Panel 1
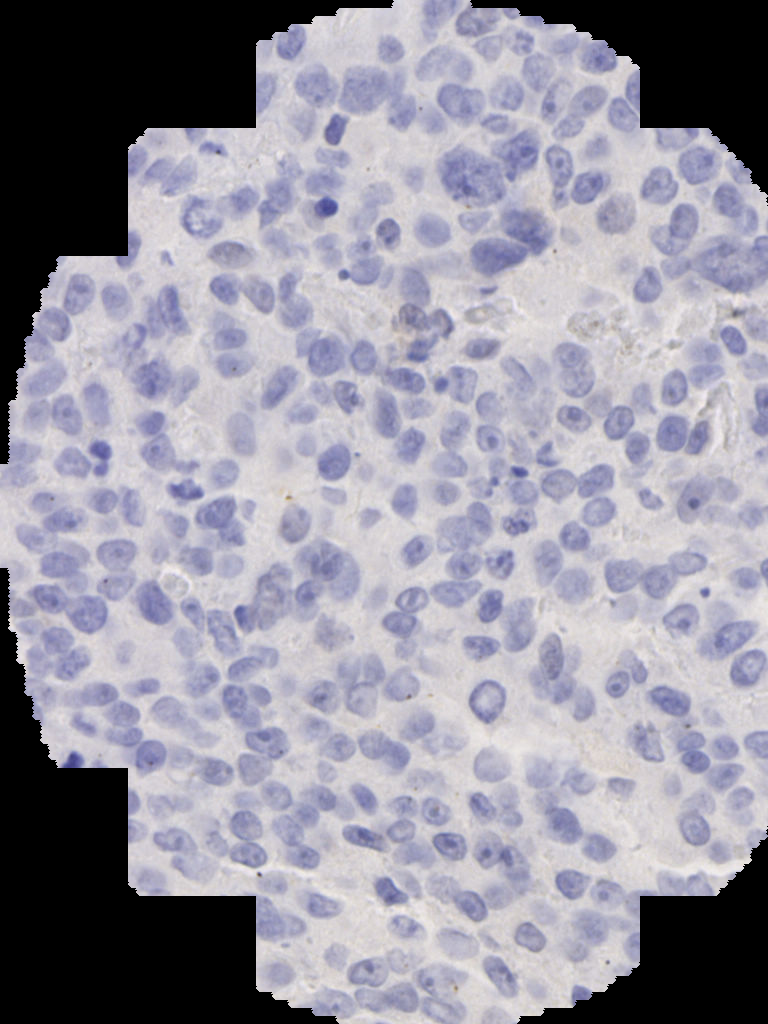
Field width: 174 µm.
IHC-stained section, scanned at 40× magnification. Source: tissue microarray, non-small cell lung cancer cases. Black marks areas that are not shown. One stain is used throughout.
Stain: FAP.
The field consists mainly of tumor cells.
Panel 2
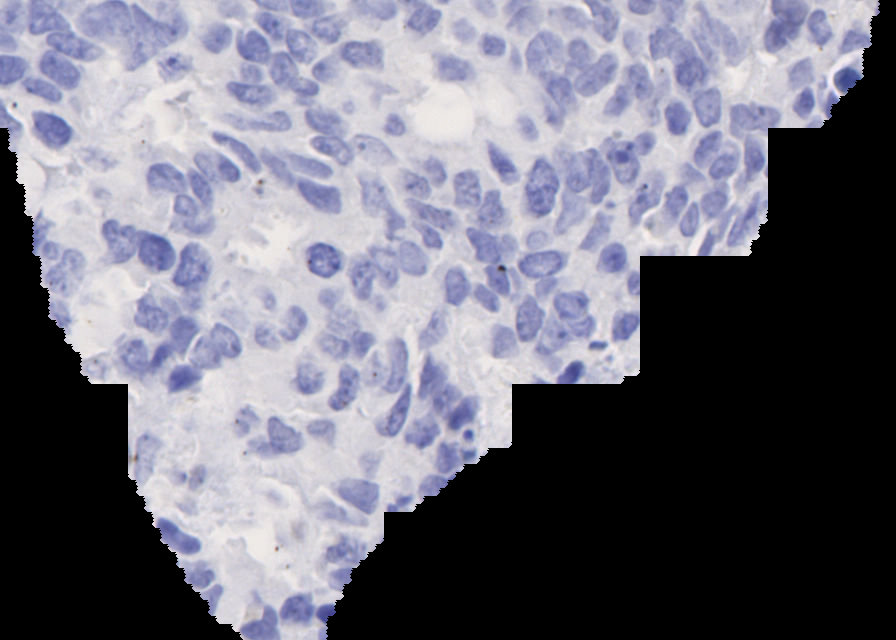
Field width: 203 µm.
Tissue type: tumor cells.
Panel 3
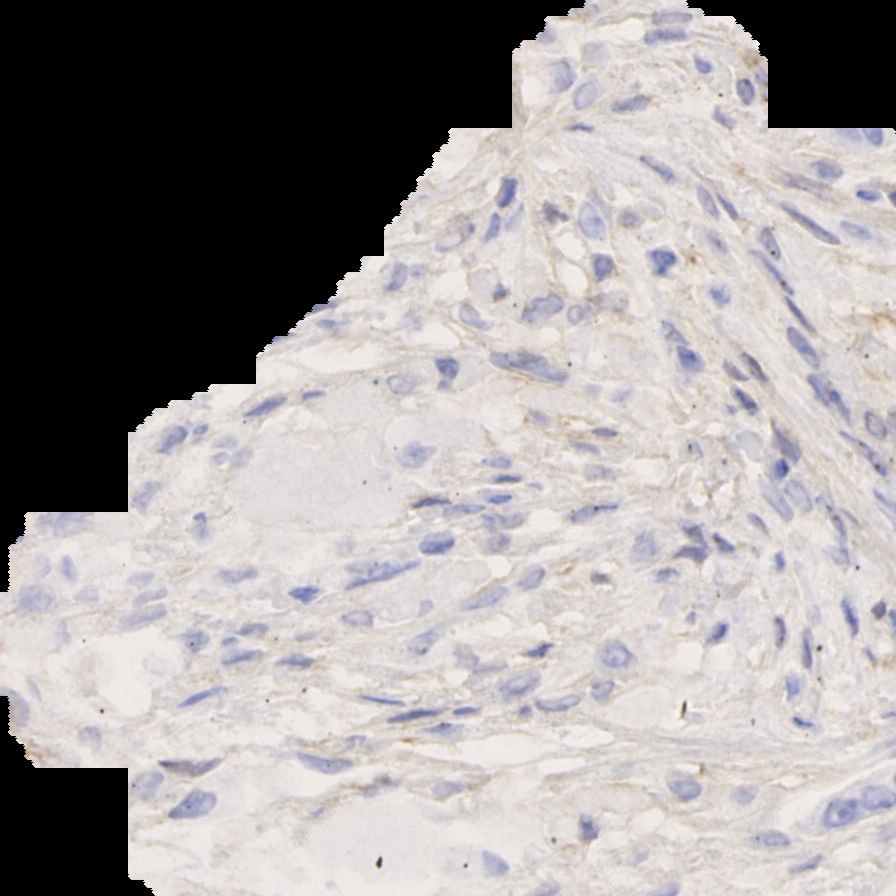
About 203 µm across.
Tissue type: stromal tissue.
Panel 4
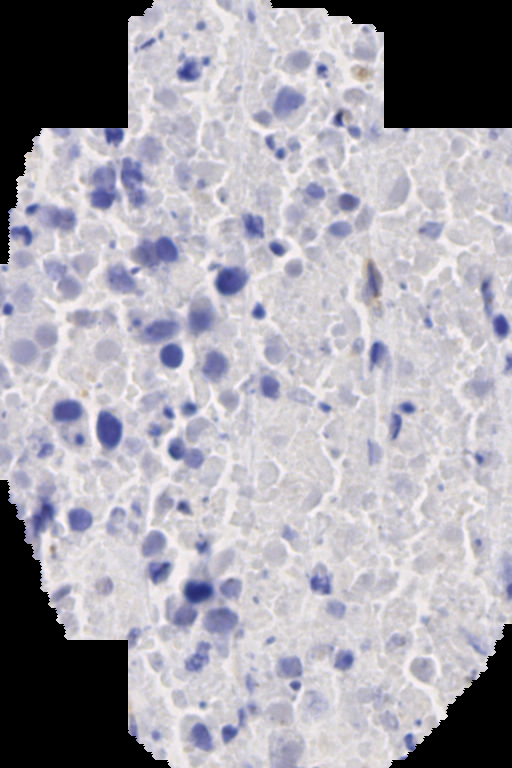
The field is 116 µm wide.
Necrotic tissue.